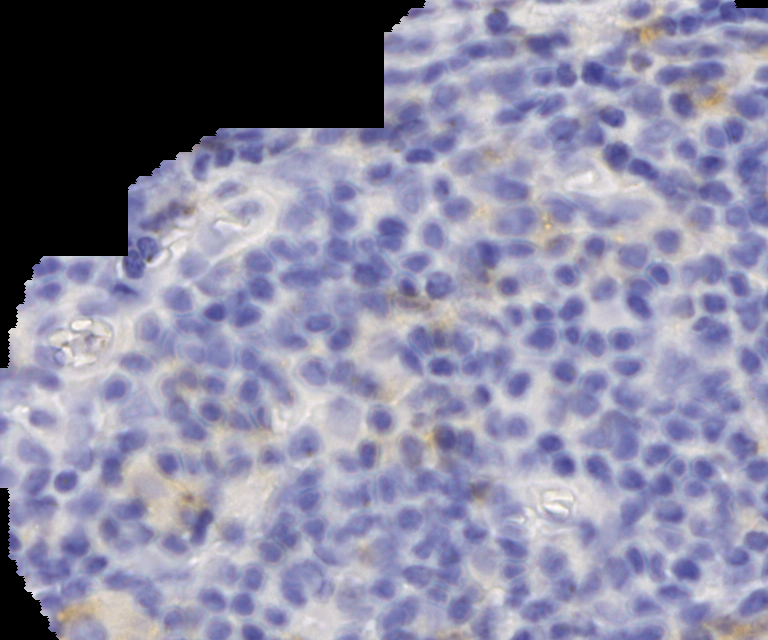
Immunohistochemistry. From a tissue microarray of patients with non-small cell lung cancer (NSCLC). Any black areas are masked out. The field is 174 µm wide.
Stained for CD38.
Immune cells.